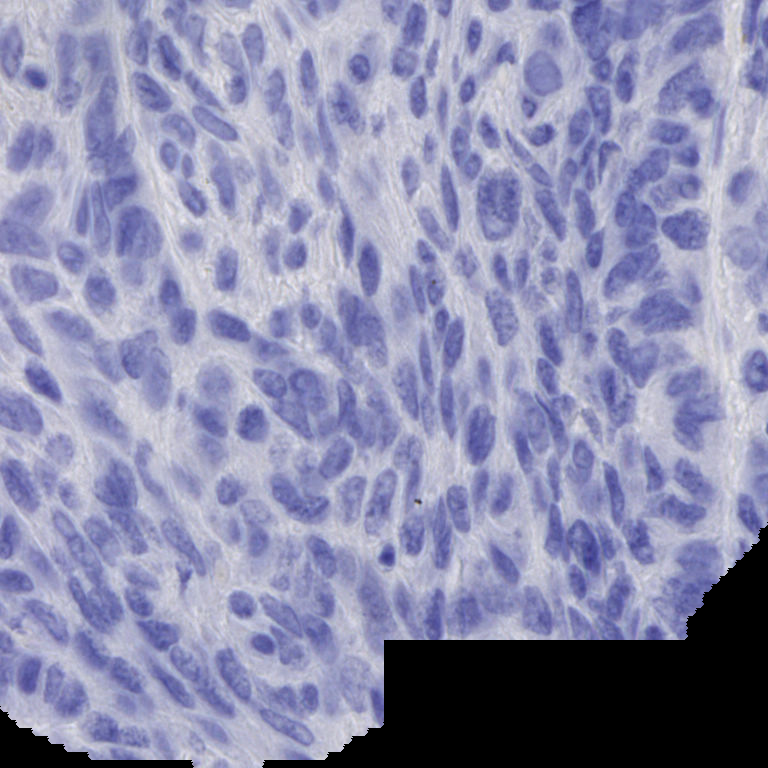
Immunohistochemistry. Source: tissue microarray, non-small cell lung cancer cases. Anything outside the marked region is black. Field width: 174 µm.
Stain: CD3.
Tissue type: tumor.